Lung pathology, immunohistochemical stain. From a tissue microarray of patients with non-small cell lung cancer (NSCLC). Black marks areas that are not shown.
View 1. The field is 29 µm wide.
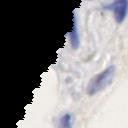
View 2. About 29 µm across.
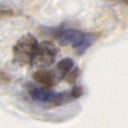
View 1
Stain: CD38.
Predominantly alveoli.
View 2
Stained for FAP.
Alveoli.